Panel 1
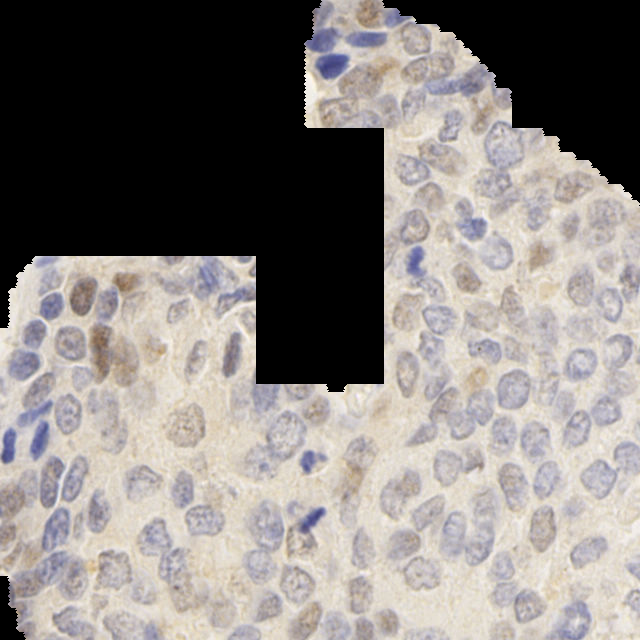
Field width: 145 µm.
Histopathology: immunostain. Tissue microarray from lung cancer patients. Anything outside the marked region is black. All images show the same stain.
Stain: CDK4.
This field shows tumor.
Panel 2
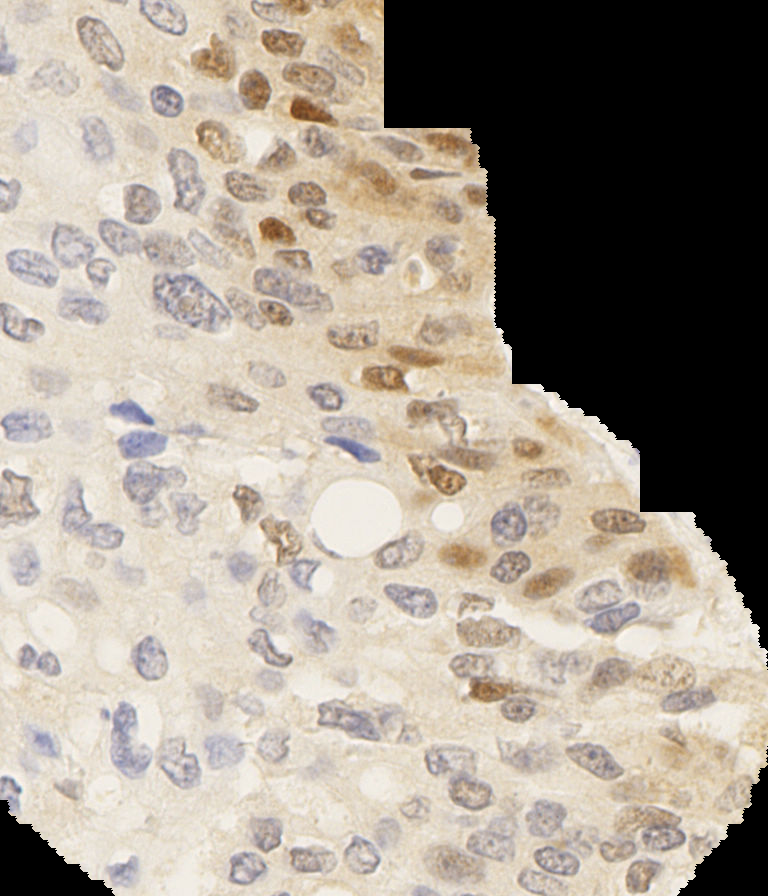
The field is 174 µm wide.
Tissue type: tumor.
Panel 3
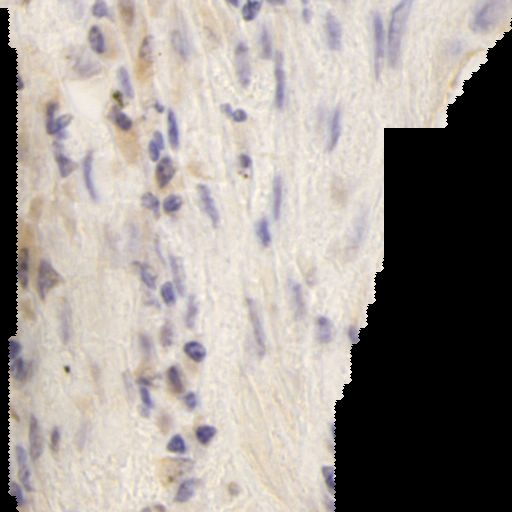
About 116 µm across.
This field shows stroma.
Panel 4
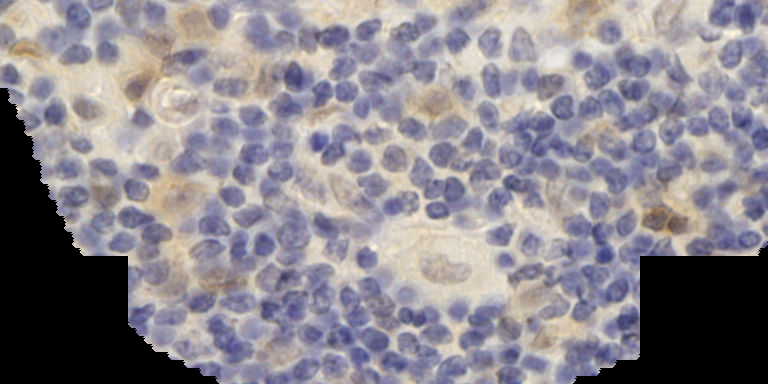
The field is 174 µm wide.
Immune cells.
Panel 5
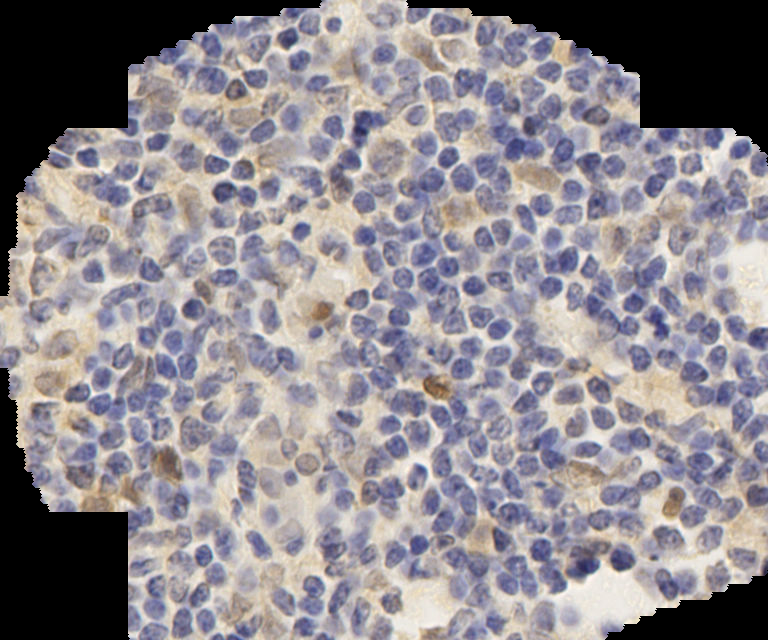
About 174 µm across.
This field shows immune cells.
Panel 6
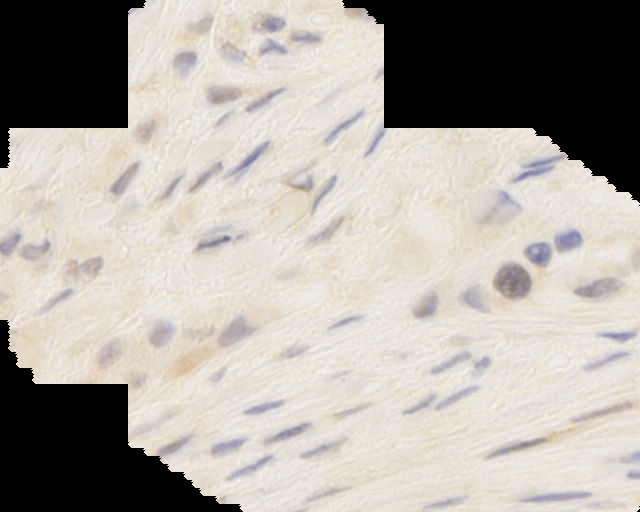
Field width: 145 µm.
The field consists mainly of stroma.